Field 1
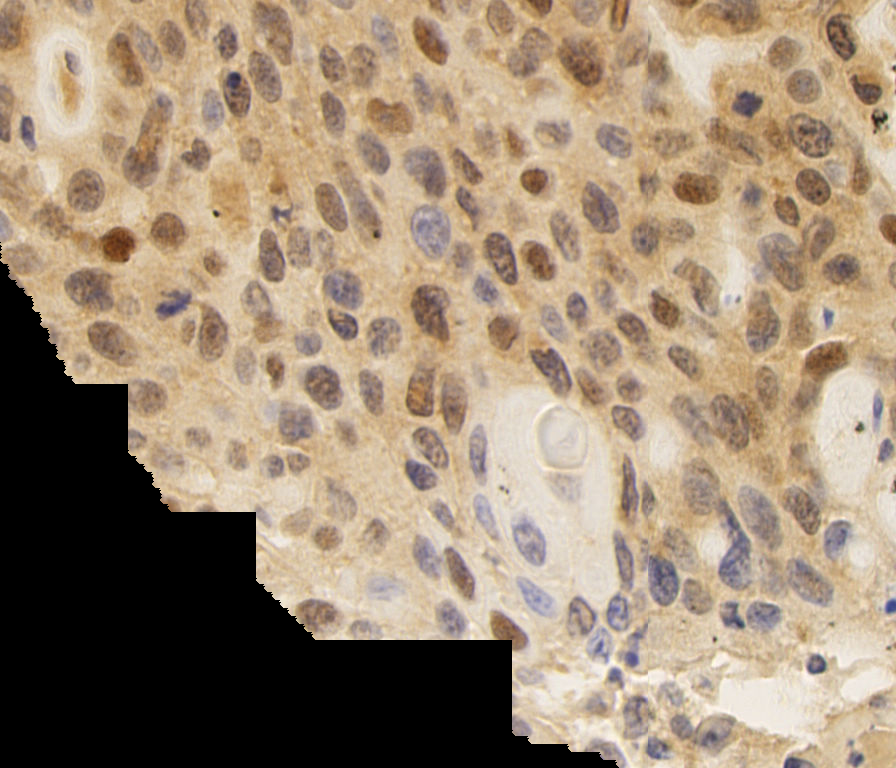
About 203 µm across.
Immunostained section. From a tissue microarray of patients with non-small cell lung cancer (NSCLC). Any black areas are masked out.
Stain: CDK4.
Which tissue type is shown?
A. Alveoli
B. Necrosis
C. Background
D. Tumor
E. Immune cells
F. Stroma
D. Tumor
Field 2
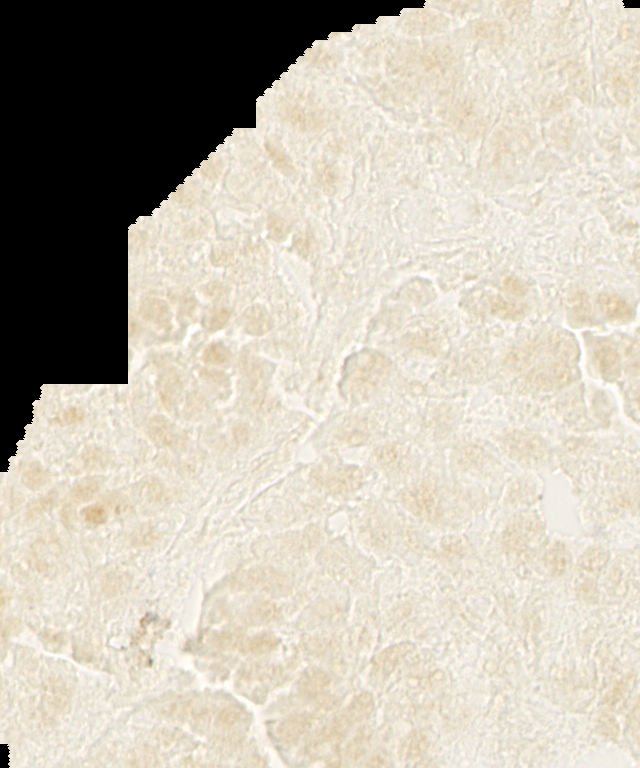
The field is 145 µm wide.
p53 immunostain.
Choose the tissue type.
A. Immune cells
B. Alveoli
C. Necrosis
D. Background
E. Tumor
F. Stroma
C. Necrosis